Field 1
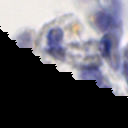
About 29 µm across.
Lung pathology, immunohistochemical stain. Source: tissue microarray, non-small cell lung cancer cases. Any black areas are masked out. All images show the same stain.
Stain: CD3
Tissue: alveoli
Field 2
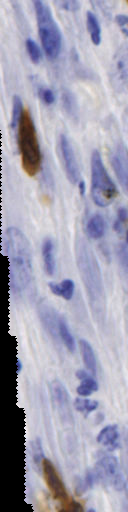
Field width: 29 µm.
Tissue: stroma
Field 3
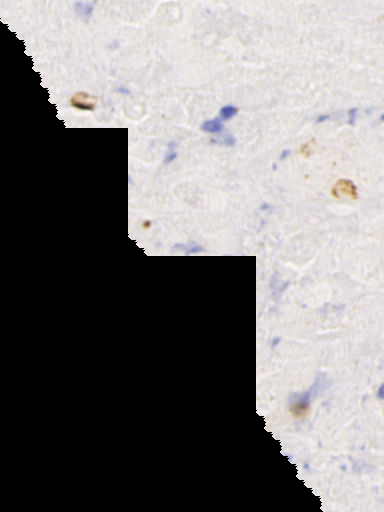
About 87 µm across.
Tissue: necrosis